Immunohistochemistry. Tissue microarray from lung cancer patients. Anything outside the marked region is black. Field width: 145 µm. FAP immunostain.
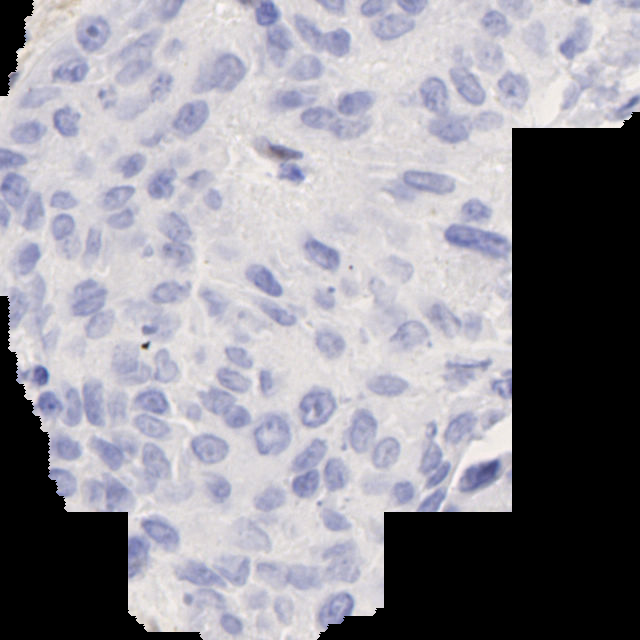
The field consists mainly of tumor cells.